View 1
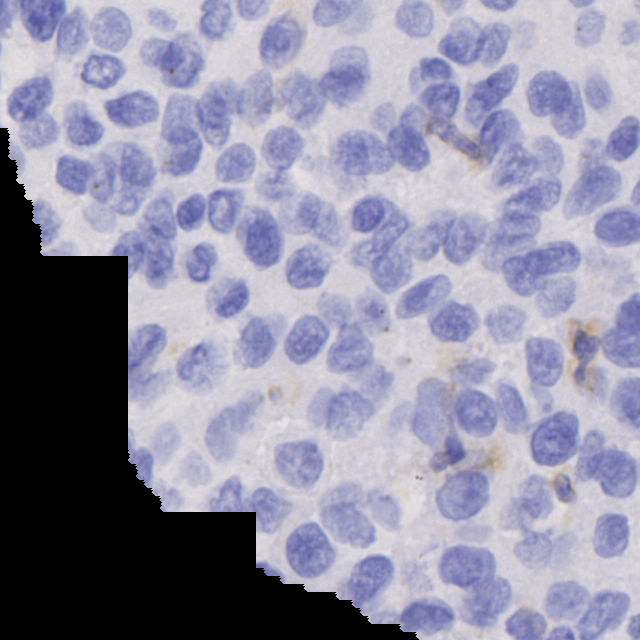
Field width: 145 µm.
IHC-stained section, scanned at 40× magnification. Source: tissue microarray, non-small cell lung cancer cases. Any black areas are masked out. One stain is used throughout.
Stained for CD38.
{"tissue": "tumor"}
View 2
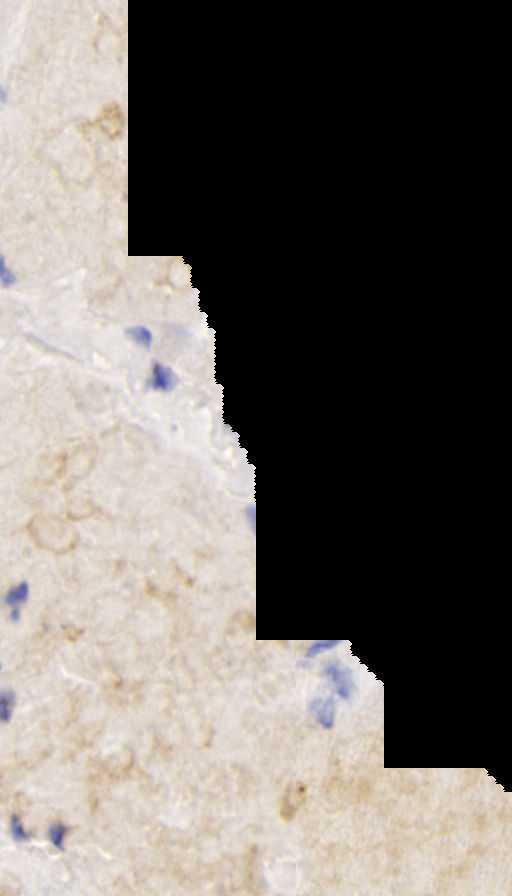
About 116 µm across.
{"tissue": "necrosis"}
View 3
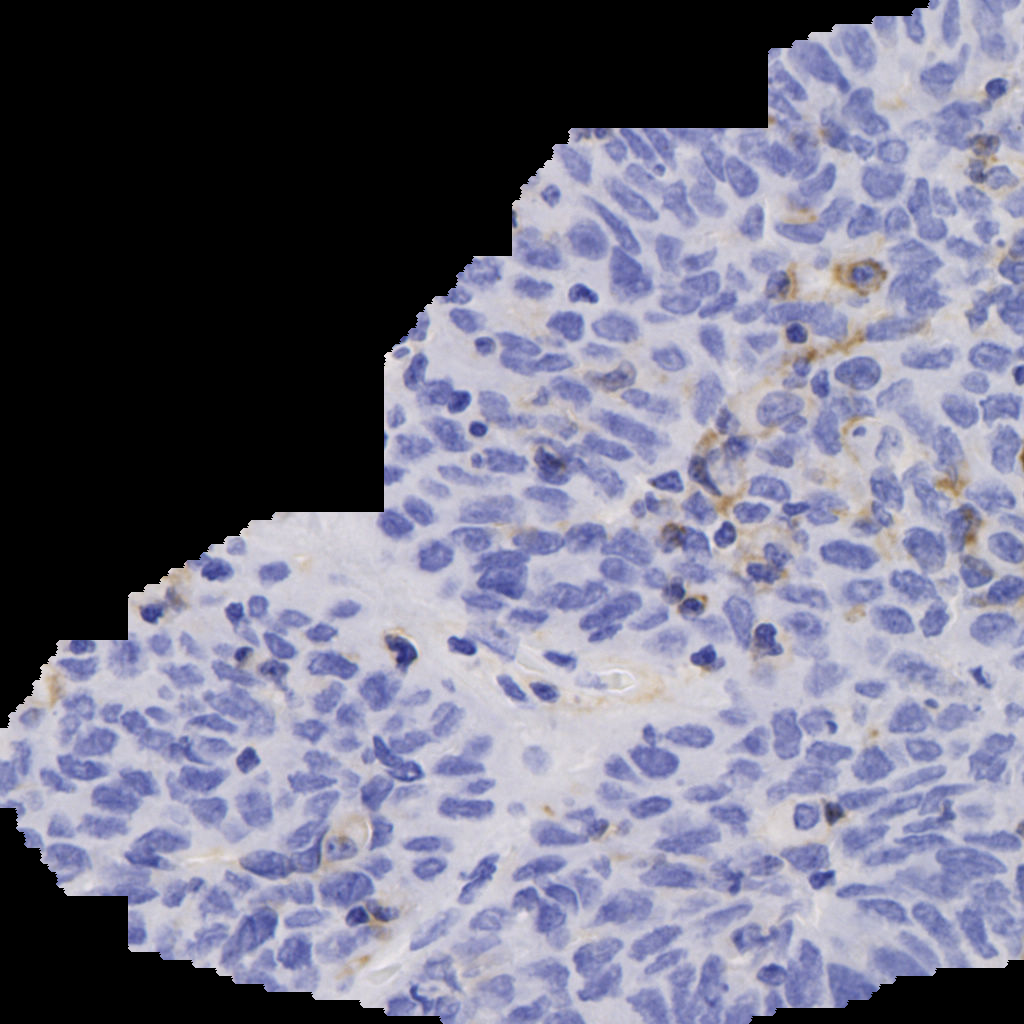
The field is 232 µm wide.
{"tissue": "tumor"}